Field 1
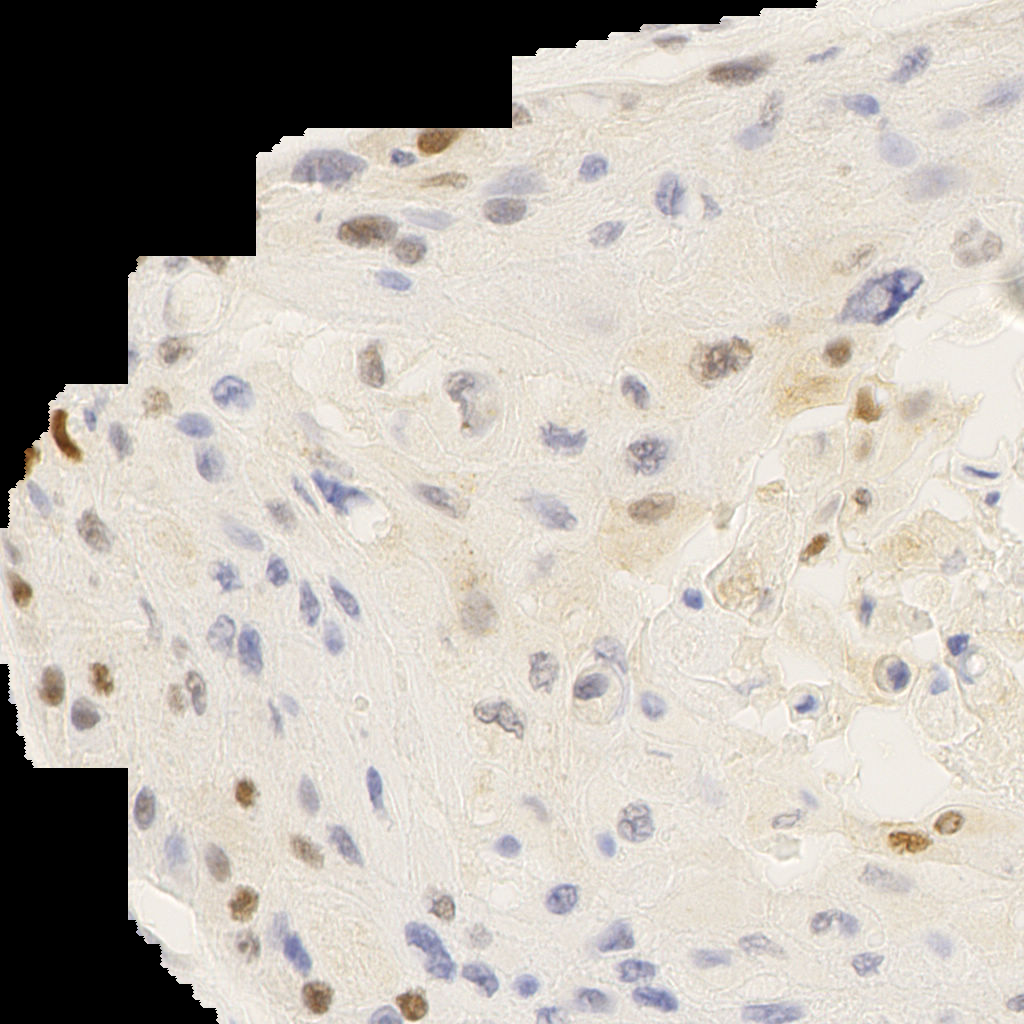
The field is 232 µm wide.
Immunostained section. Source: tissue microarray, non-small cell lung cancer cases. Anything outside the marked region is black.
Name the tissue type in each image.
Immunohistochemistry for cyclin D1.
Tumor.
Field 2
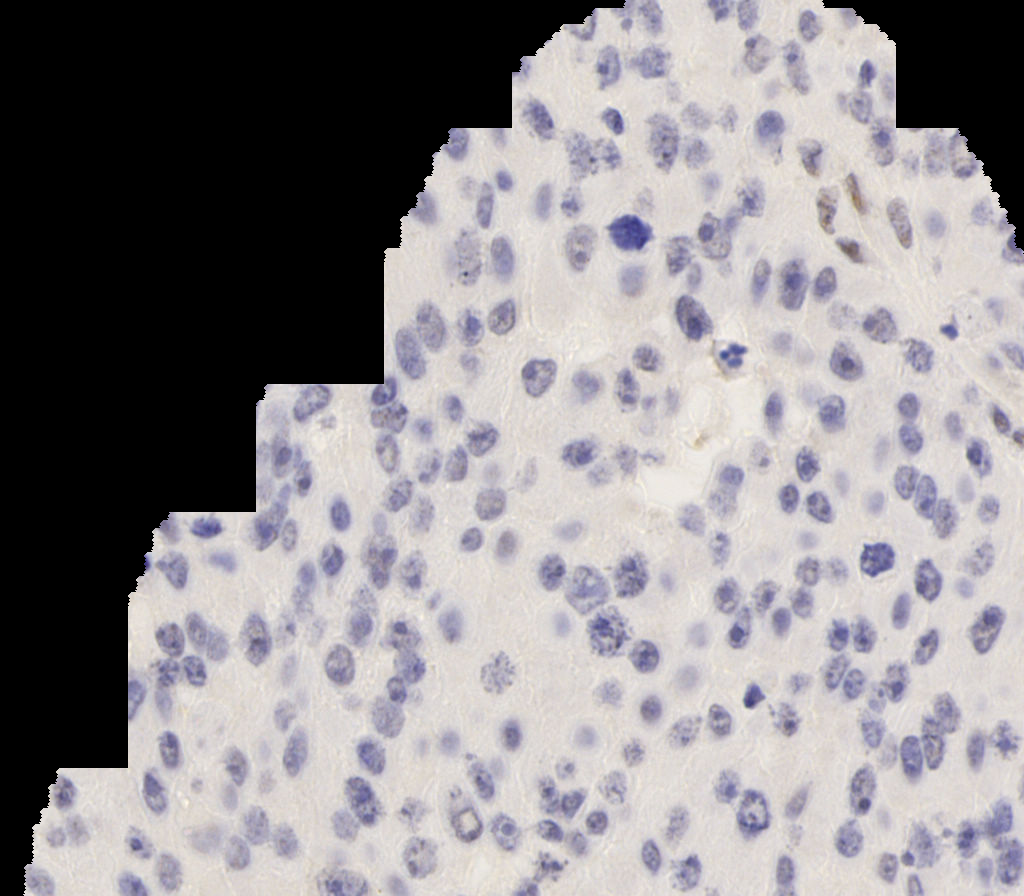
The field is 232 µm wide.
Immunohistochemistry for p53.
Tumor.
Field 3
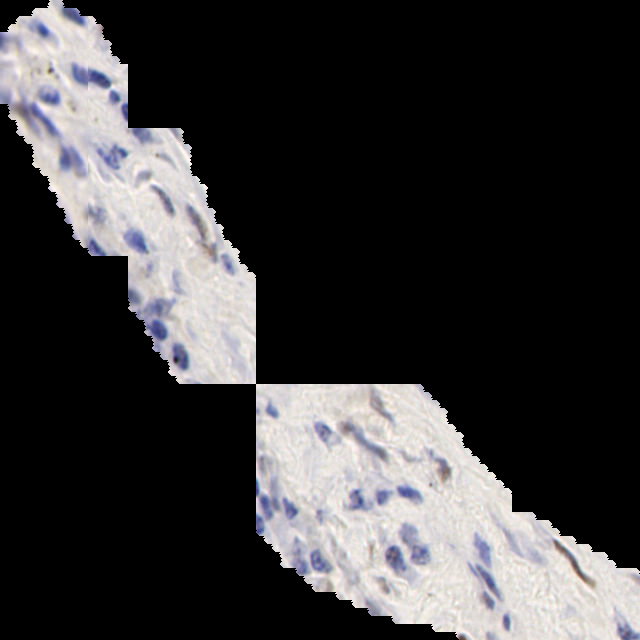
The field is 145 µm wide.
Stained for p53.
Stroma.
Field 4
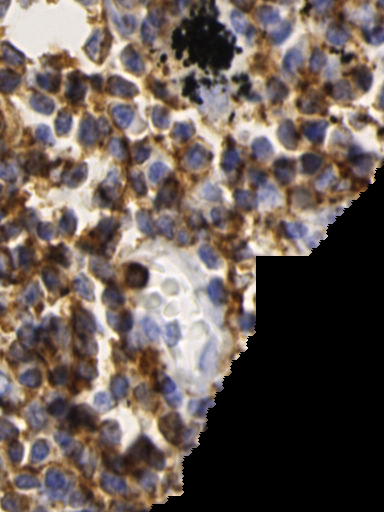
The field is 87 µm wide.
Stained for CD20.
Immune cells.